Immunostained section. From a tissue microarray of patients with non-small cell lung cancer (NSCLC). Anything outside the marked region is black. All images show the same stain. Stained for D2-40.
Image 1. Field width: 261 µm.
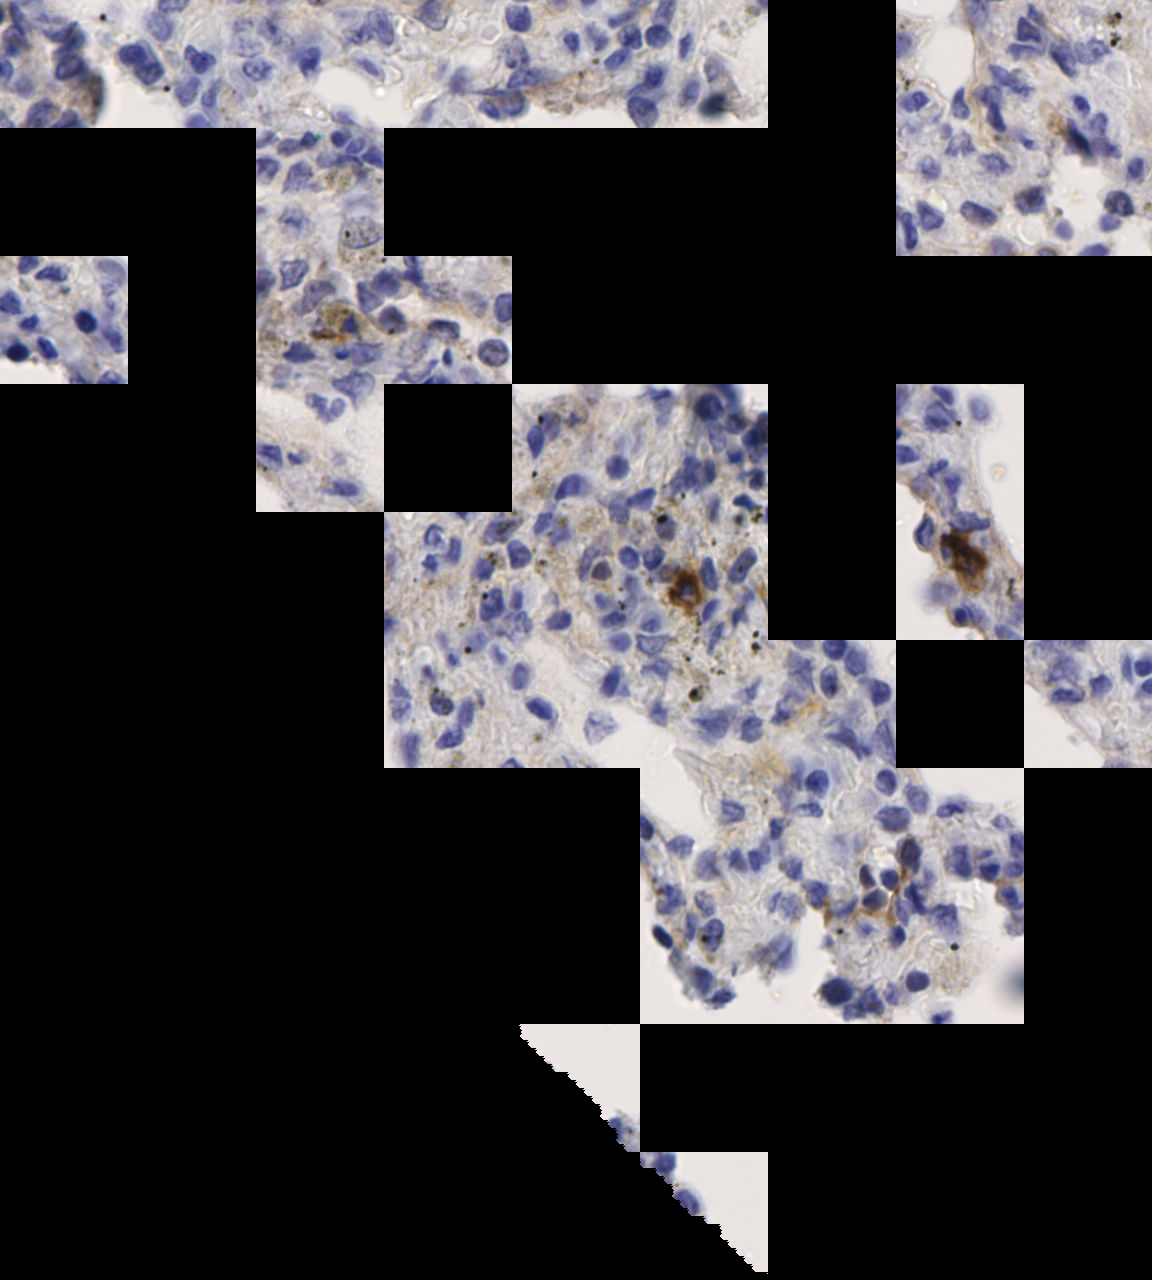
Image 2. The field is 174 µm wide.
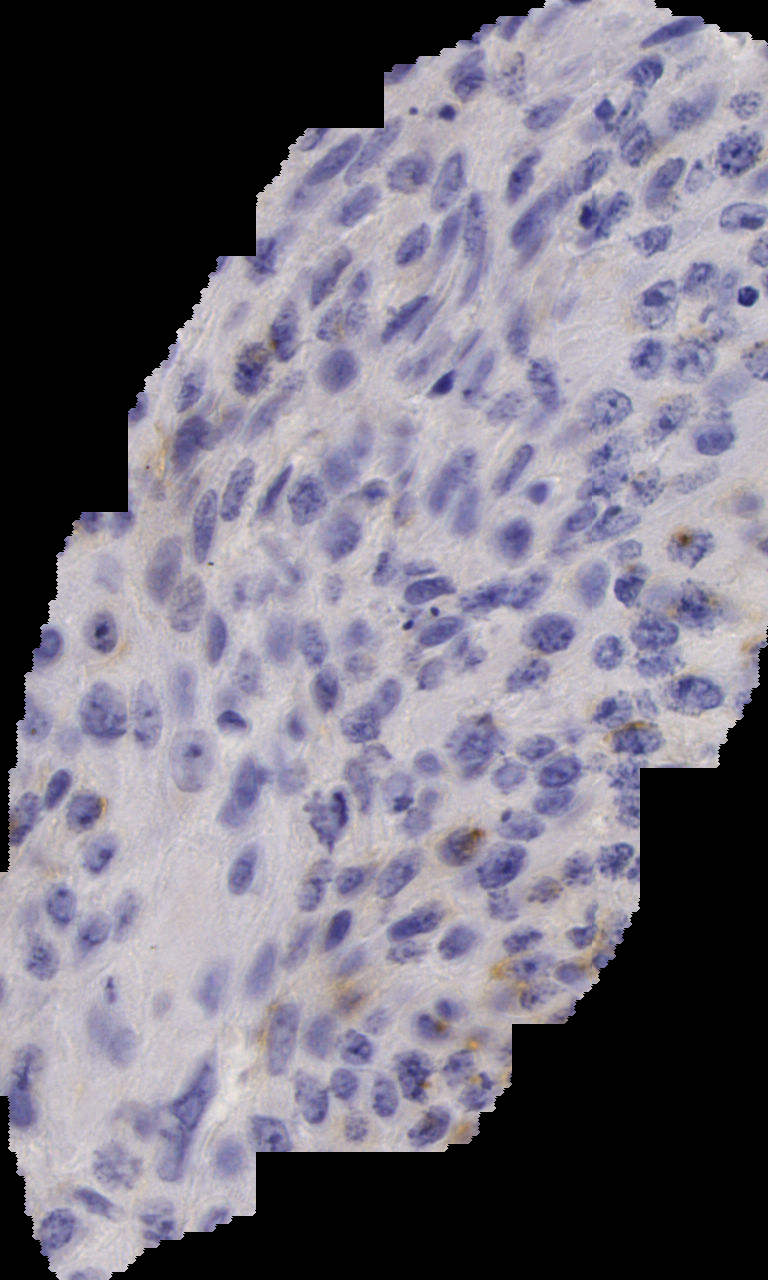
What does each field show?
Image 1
Alveoli.
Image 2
Tumor.